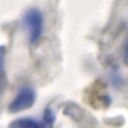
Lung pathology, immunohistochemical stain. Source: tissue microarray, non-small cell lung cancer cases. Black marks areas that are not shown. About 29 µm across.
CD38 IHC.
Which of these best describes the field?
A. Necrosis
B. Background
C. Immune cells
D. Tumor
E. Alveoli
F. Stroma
E. Alveoli